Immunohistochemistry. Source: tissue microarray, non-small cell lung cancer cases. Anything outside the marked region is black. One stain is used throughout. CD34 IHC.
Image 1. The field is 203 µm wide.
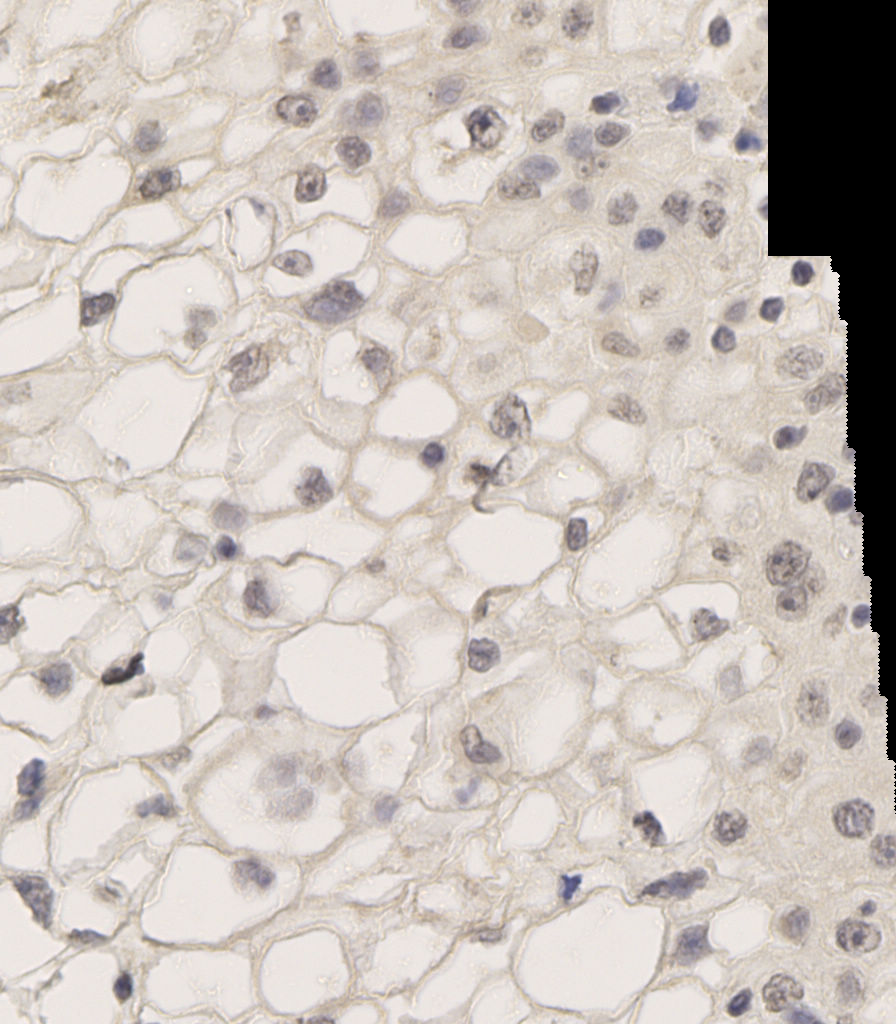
This field shows tumor.
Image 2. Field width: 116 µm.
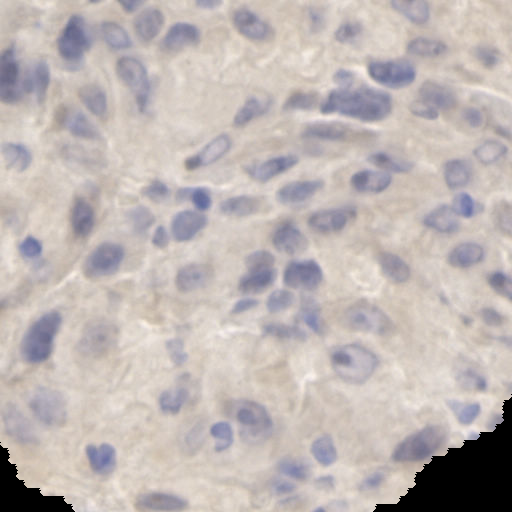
Tissue type: tumor.